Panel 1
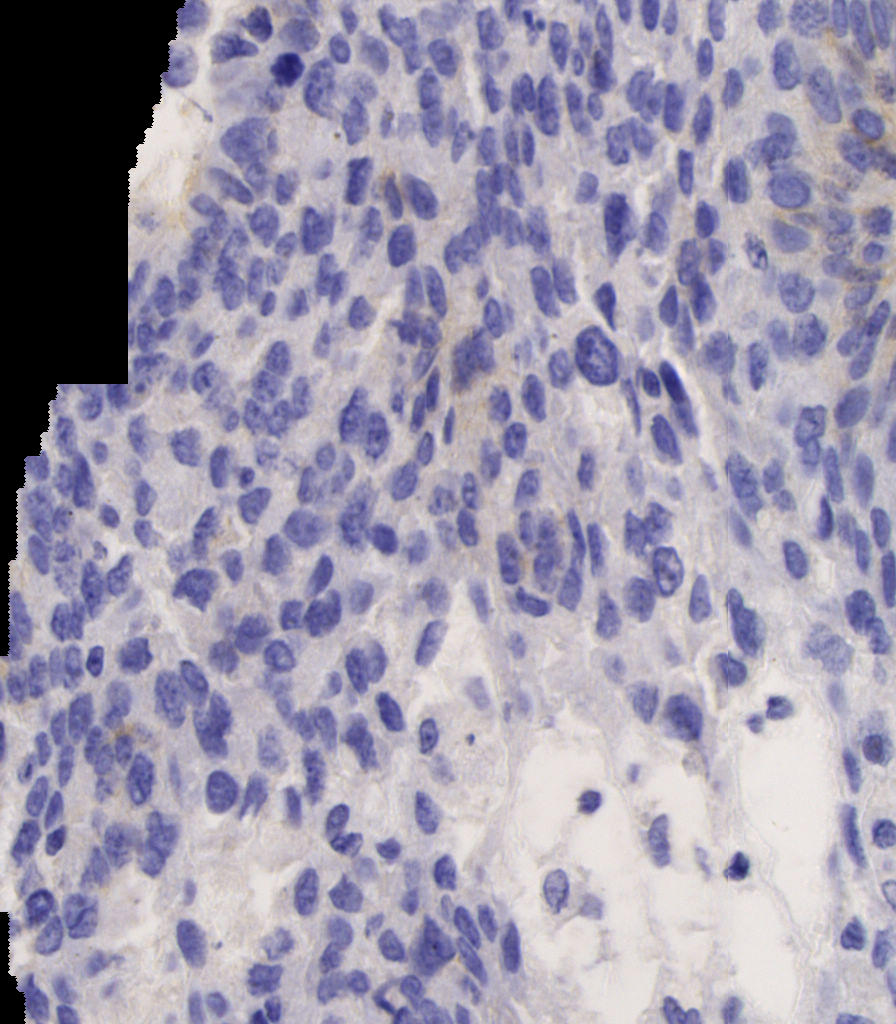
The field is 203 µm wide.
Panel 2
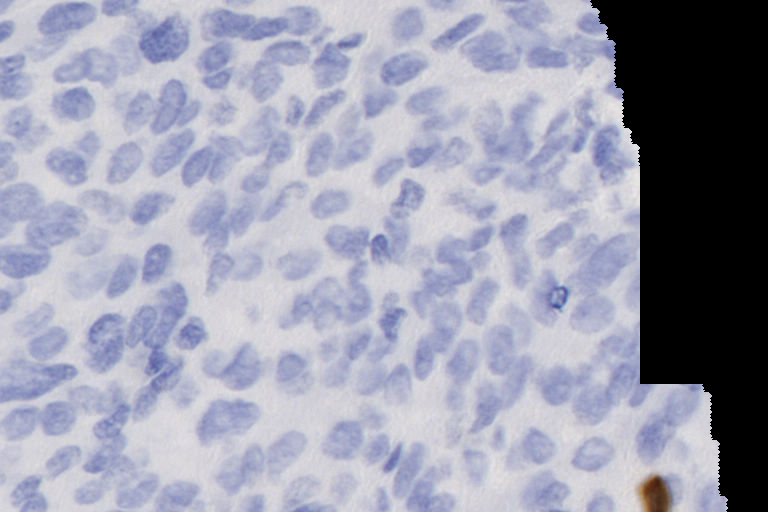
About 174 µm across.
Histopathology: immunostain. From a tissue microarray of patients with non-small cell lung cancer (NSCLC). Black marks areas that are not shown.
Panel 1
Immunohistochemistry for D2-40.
This field shows tumor tissue.
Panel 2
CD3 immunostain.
The region was marked as tumor tissue.